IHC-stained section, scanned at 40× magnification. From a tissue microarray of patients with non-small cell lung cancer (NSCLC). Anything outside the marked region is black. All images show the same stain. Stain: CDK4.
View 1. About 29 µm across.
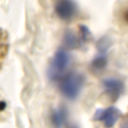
Tissue: alveoli
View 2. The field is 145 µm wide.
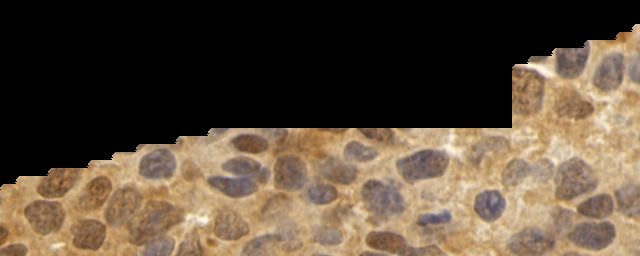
Tissue: tumor